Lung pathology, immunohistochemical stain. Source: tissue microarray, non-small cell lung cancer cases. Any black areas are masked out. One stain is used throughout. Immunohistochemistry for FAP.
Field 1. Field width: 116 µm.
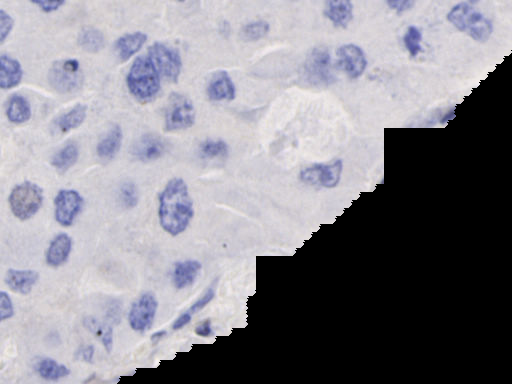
The field consists mainly of tumor.
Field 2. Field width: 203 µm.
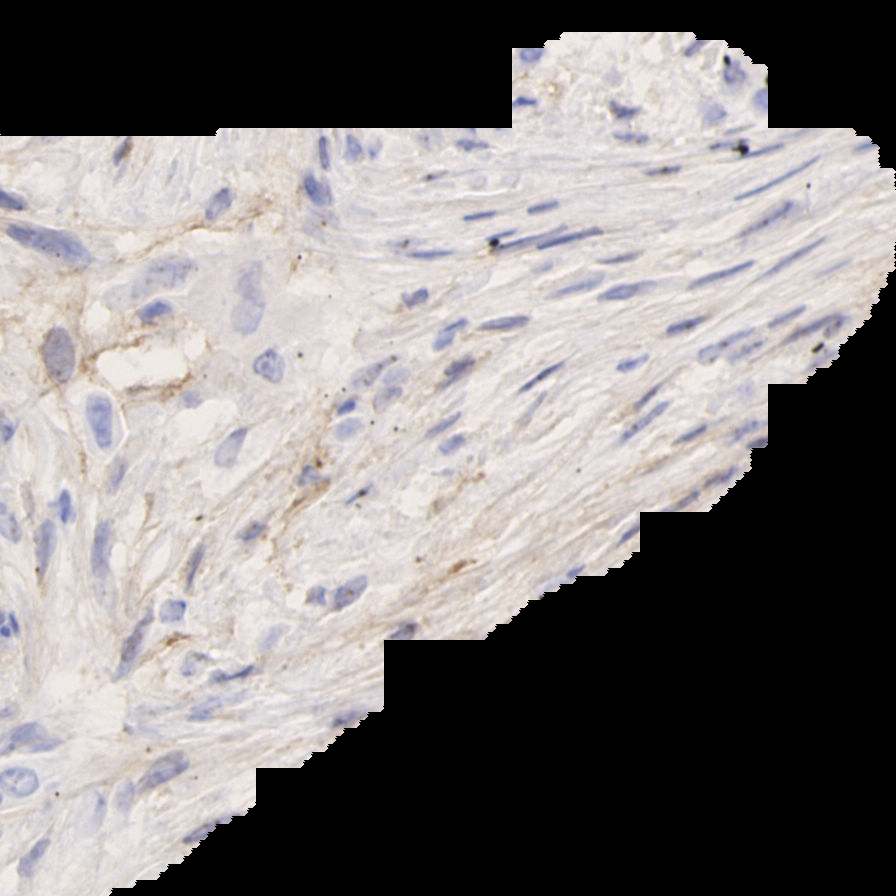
Predominantly stroma.